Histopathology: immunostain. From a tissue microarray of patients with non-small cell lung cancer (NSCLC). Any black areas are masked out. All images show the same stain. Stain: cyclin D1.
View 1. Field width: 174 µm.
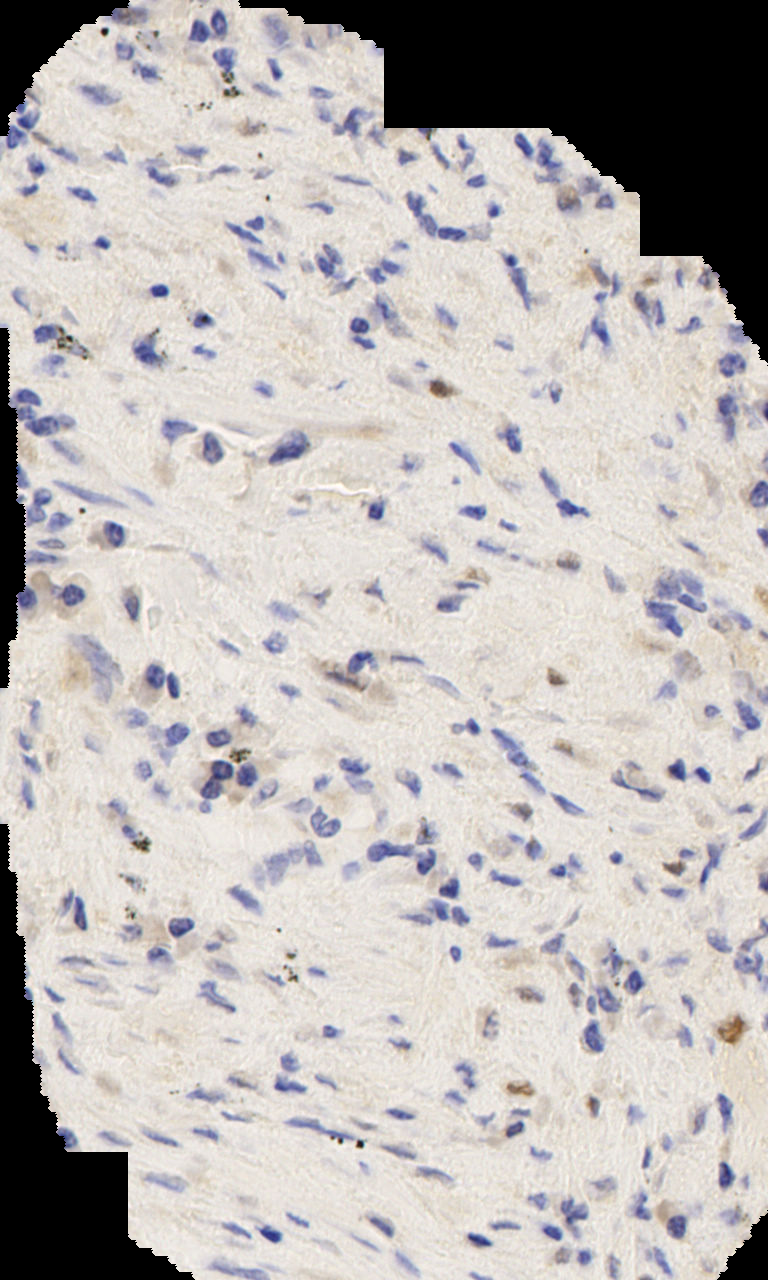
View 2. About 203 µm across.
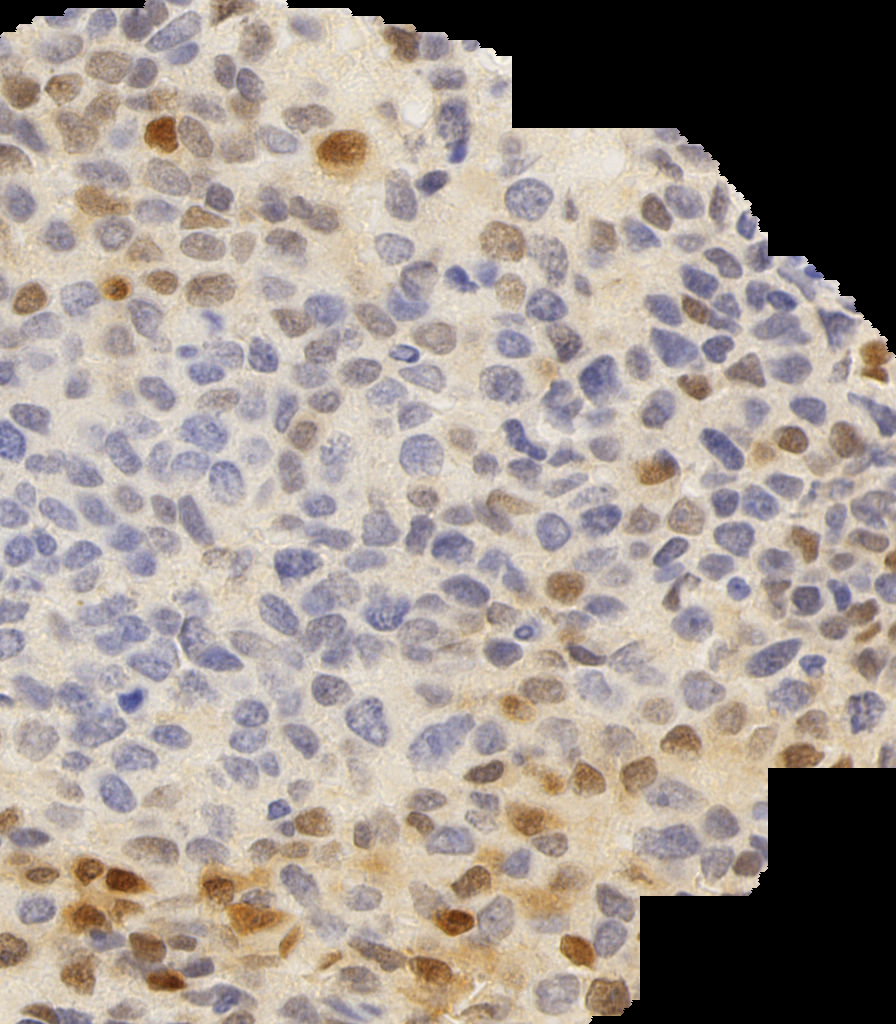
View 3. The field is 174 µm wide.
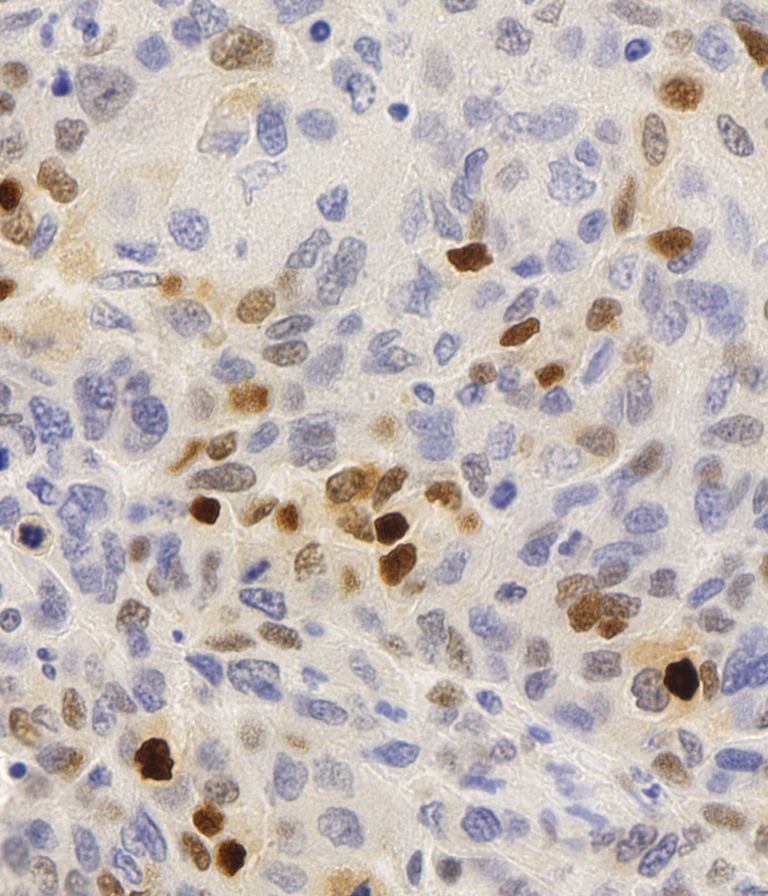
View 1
Tissue: stroma
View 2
Tissue: tumor
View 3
Tissue: tumor